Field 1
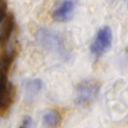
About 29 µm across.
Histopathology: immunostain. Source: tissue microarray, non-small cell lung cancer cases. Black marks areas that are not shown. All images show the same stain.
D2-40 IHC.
Alveoli.
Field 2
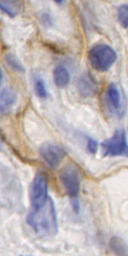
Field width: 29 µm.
Tissue type: alveoli.
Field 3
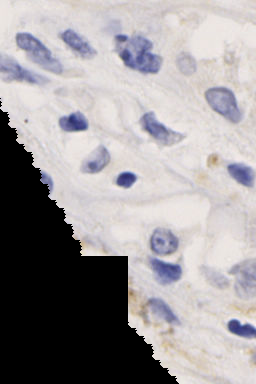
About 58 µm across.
The region was marked as stroma.
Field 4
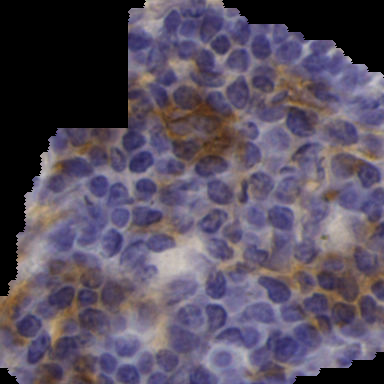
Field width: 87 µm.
This field shows immune cells.
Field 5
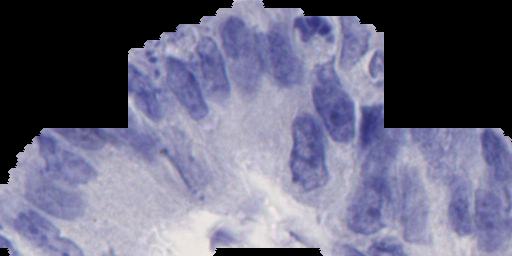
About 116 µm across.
Predominantly tumor.